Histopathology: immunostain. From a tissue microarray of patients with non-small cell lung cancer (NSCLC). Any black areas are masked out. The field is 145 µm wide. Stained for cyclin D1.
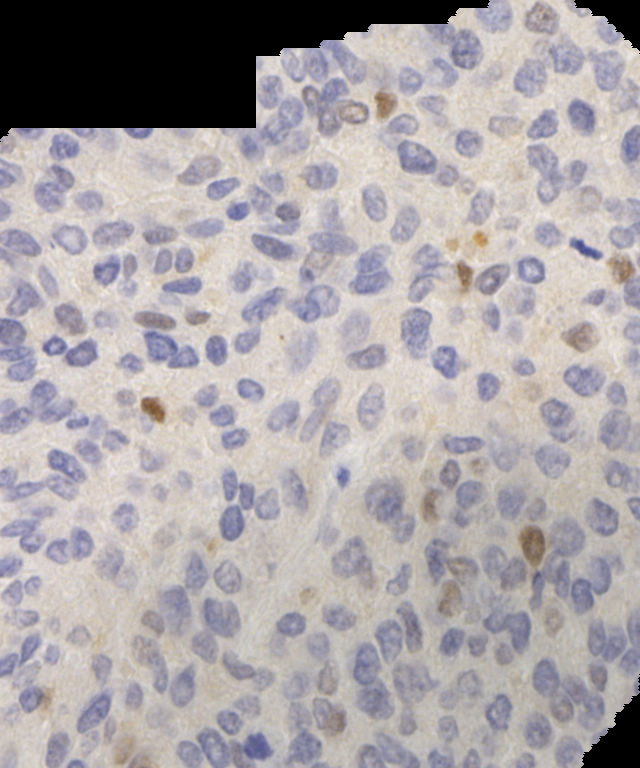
Predominantly tumor tissue.